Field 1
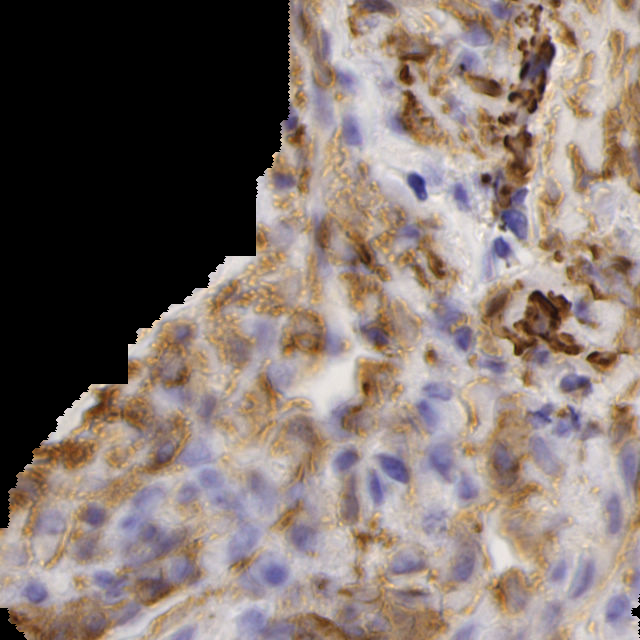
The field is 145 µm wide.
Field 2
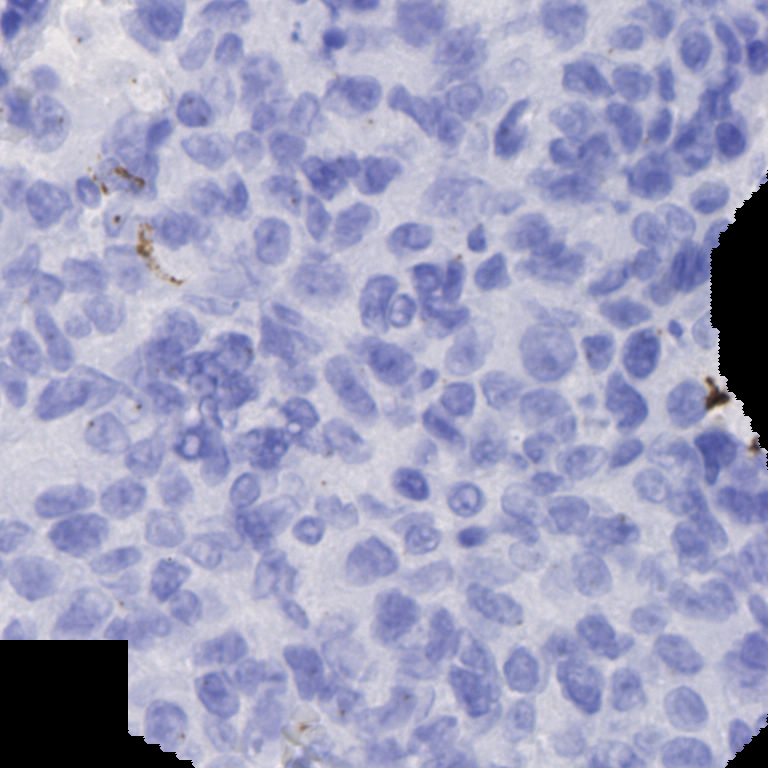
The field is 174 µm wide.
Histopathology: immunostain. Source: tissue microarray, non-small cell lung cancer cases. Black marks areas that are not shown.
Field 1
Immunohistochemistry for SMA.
Tissue type: stromal tissue.
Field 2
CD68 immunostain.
The field consists mainly of tumor cells.